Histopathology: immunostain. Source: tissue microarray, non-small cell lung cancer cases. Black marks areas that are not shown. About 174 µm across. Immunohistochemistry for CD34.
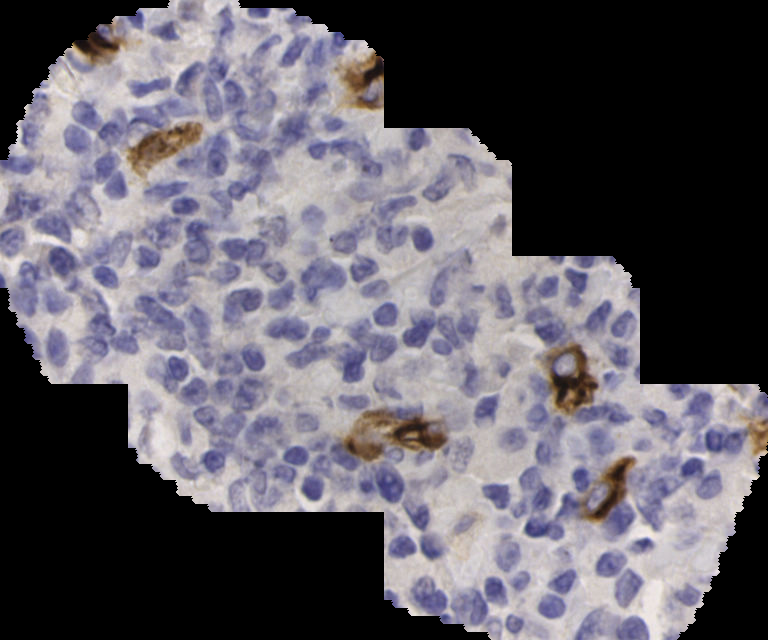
Predominantly immune cells.